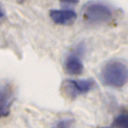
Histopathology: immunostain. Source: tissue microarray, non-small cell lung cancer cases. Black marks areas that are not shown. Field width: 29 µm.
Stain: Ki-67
Tissue: alveoli